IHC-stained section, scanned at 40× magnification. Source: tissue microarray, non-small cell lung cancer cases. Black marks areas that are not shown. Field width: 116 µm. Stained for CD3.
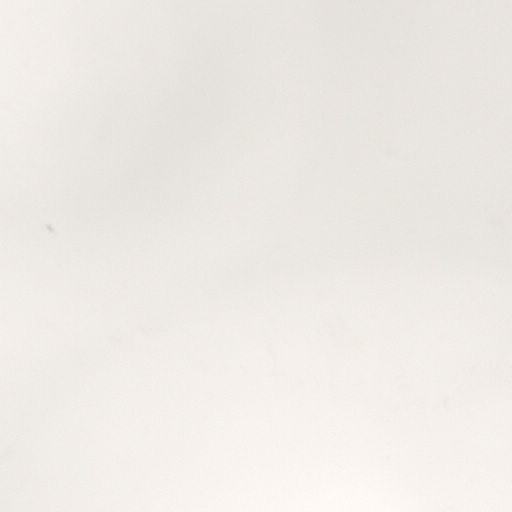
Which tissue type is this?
Background.